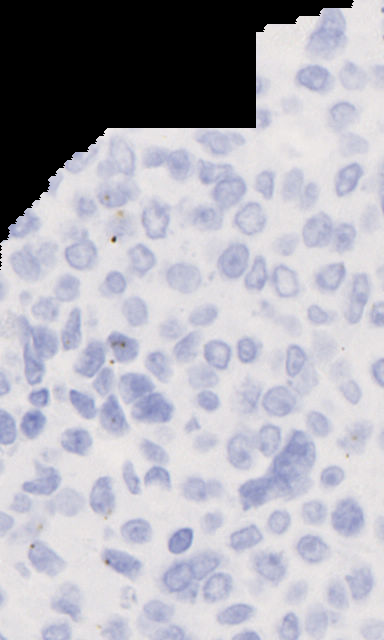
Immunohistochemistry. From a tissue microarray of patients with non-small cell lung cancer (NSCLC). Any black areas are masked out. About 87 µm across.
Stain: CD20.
Predominantly tumor cells.